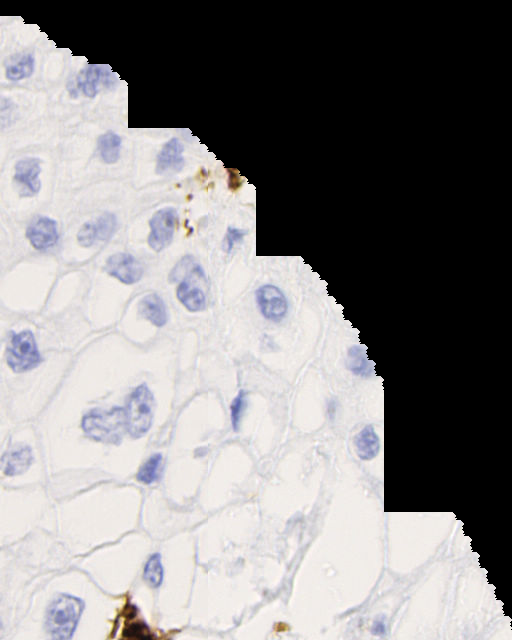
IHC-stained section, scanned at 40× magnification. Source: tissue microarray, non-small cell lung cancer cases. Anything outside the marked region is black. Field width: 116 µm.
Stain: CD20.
The field consists mainly of tumor tissue.